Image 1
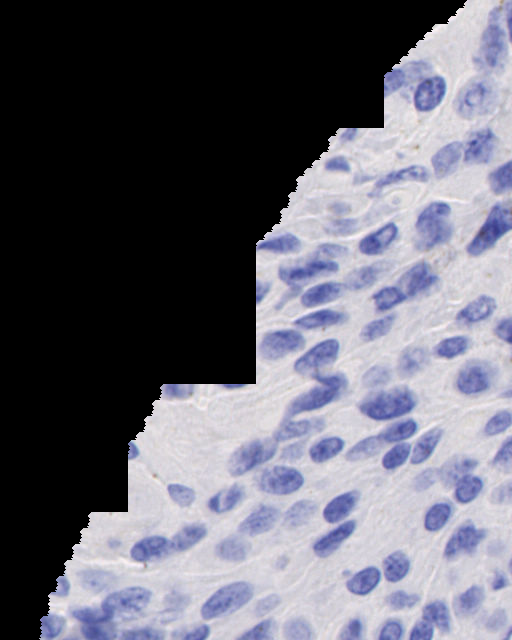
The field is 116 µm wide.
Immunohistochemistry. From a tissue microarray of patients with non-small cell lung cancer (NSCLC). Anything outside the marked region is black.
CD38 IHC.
{"tissue": "tumor"}
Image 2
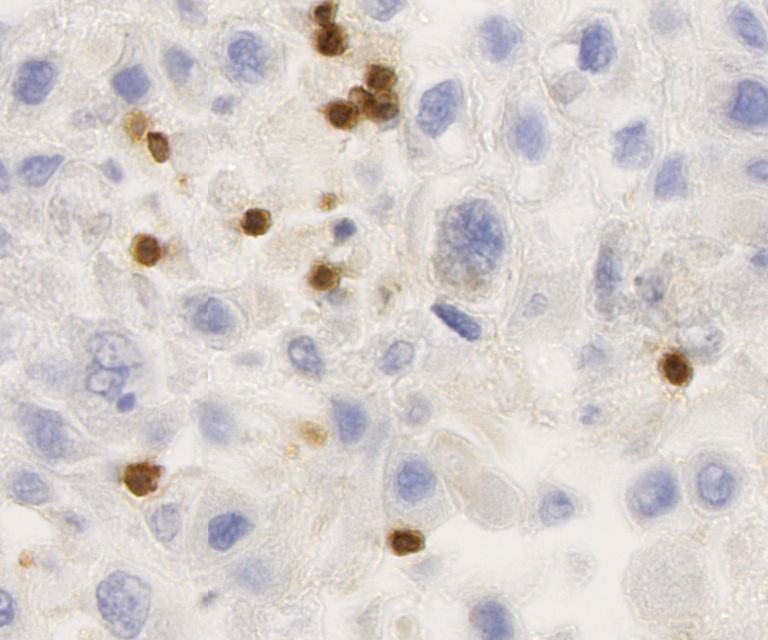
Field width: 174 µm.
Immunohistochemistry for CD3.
{"tissue": "tumor"}